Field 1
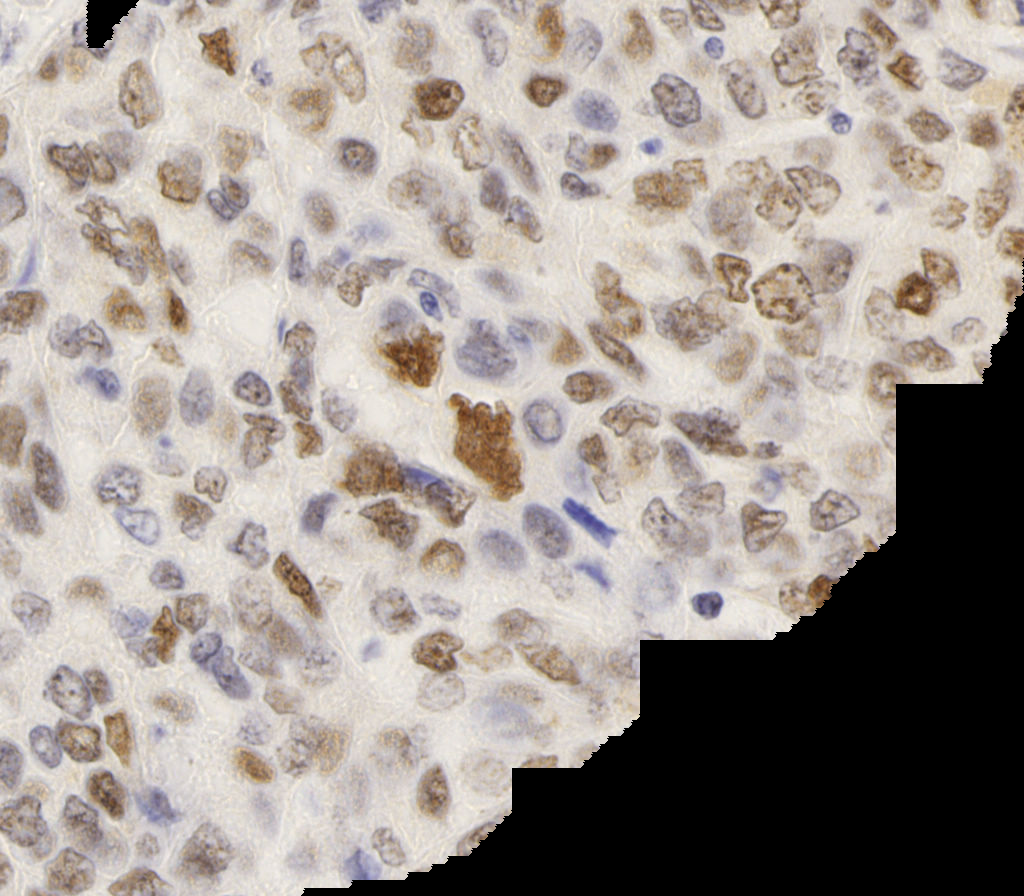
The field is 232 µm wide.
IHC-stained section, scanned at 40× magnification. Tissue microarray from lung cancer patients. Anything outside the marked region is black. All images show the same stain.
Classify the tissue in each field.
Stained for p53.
Tumor.
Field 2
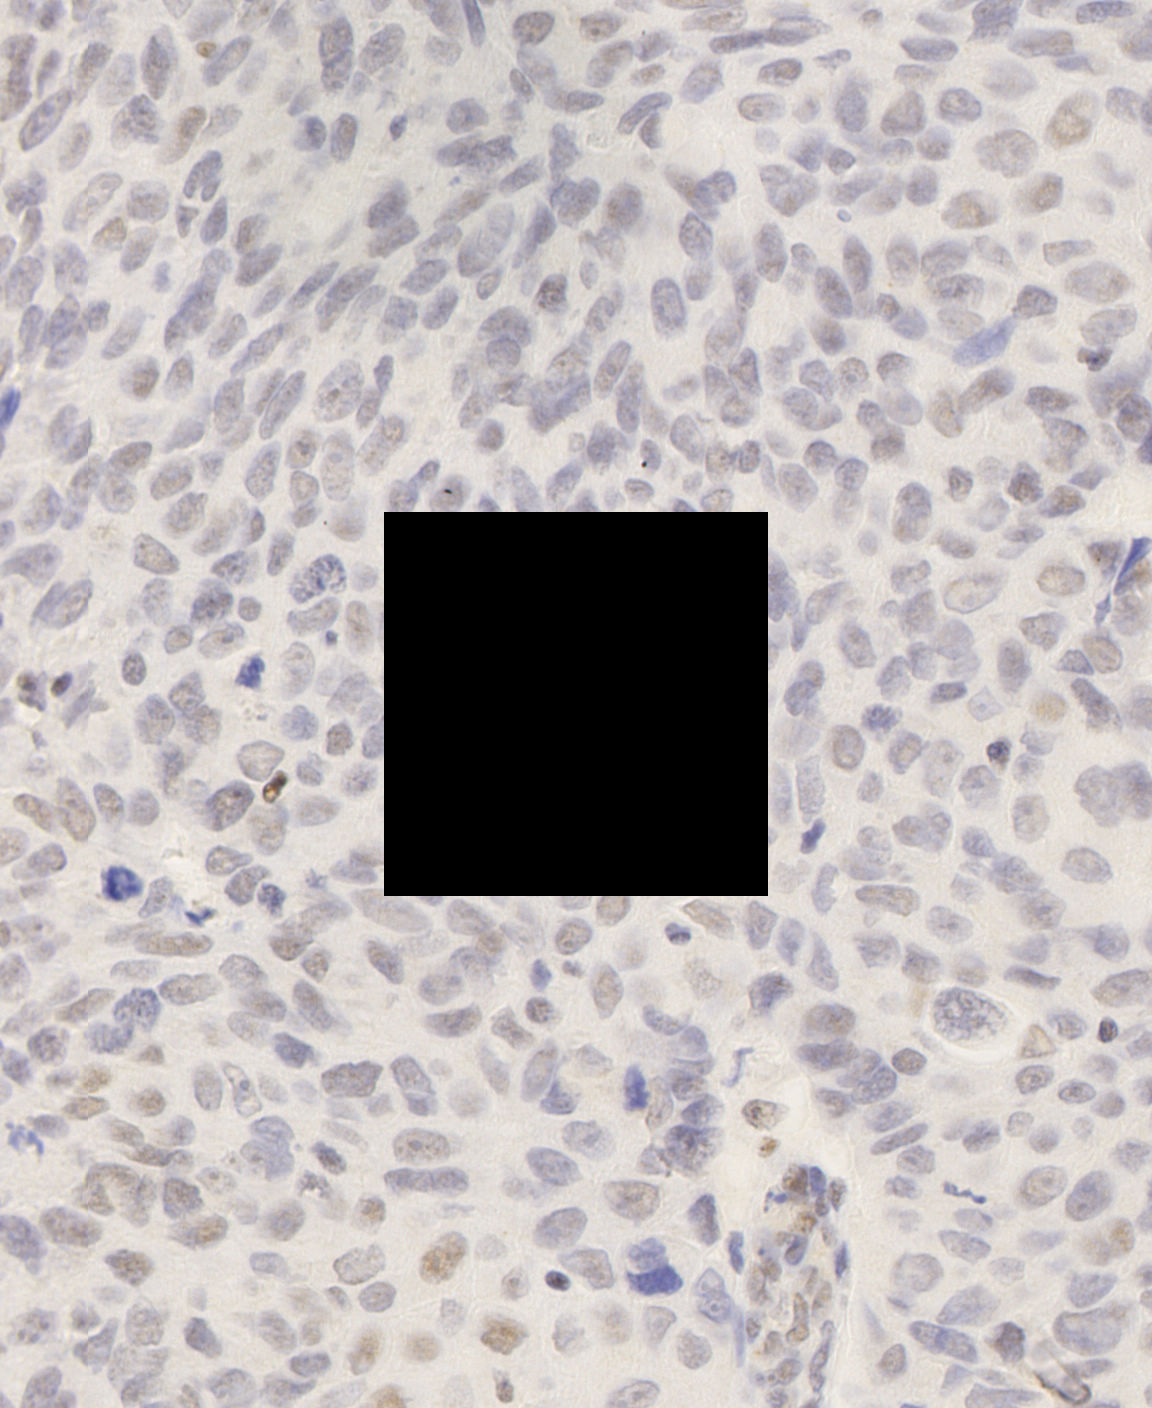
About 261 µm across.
Tumor.